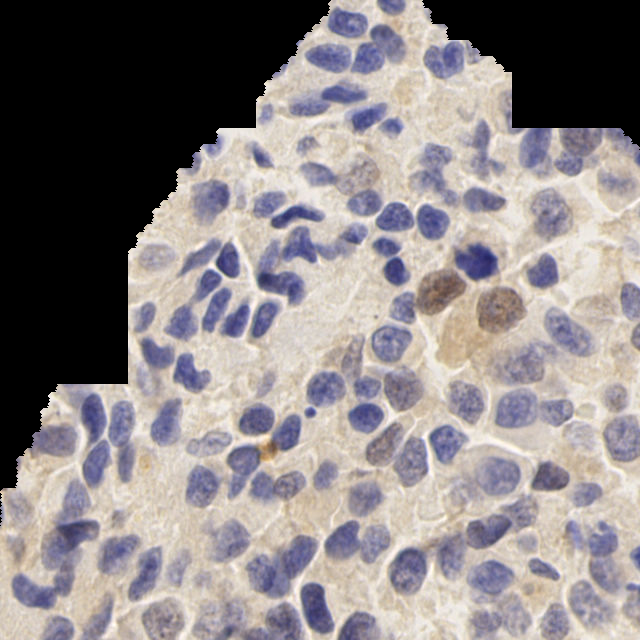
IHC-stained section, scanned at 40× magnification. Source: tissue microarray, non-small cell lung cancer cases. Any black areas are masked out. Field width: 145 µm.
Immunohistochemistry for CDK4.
This field shows tumor cells.